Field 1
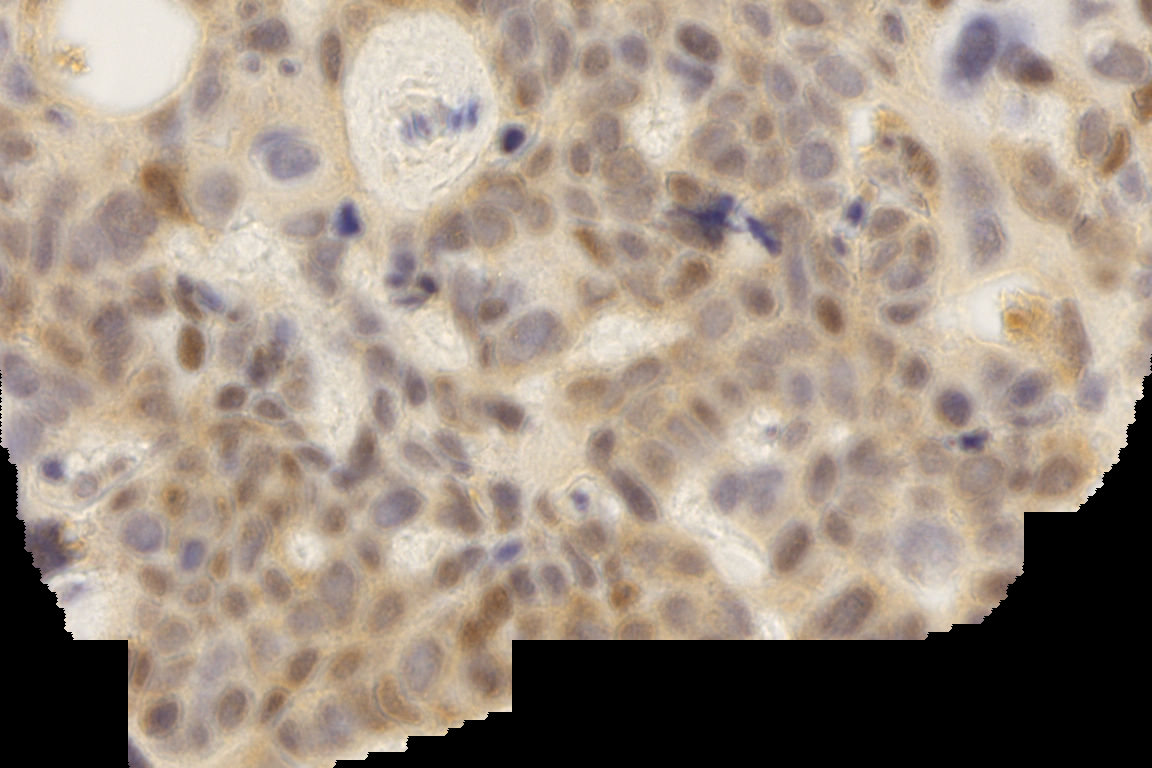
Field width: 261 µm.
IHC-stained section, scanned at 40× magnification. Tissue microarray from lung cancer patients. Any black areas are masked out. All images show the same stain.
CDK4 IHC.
This field shows tumor tissue.
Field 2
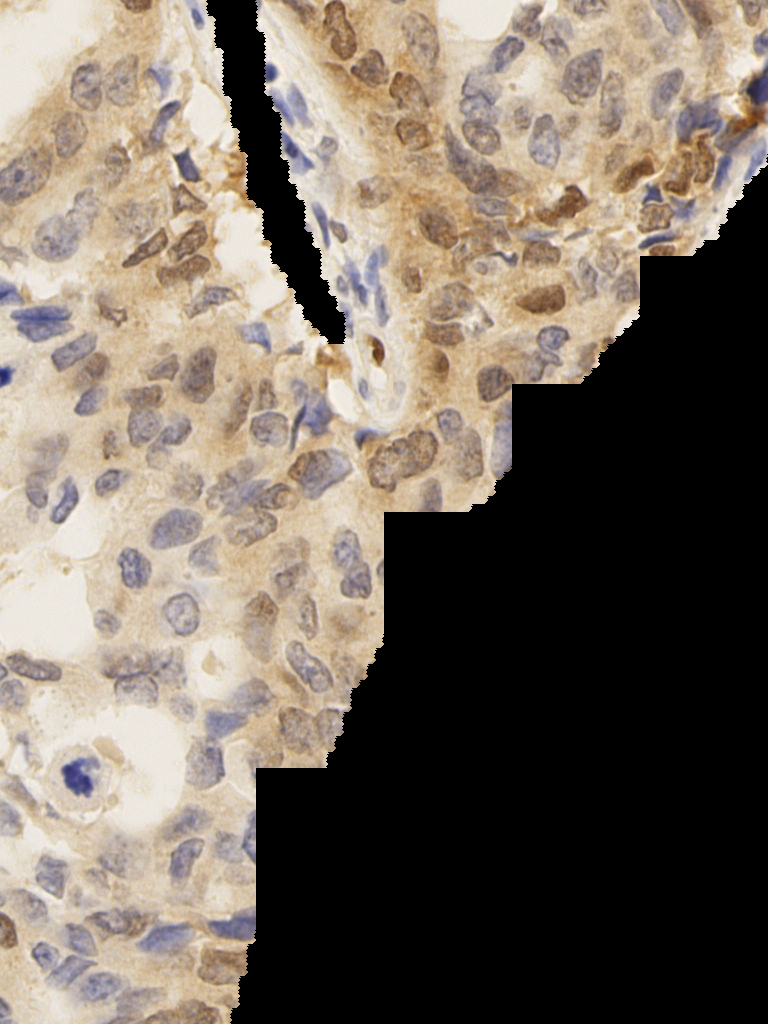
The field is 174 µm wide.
The field consists mainly of tumor tissue.
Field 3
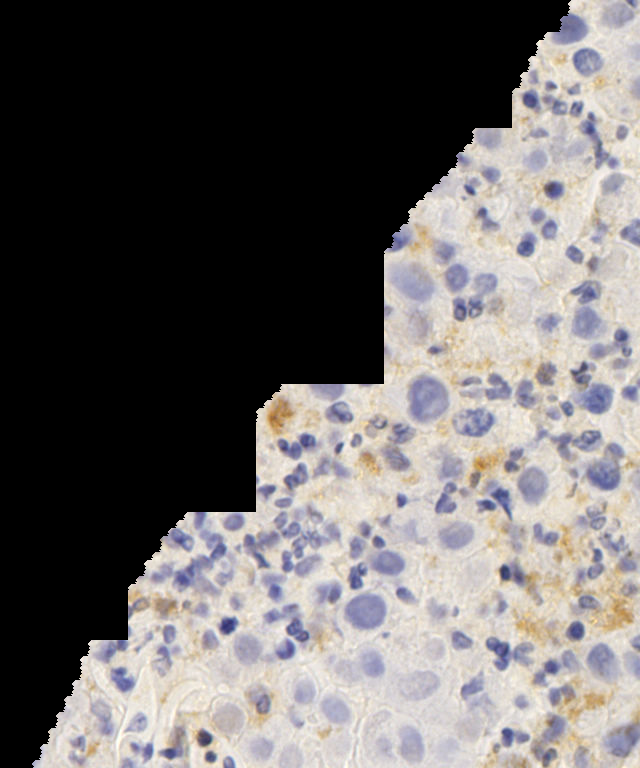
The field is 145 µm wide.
Tissue type: stromal tissue.